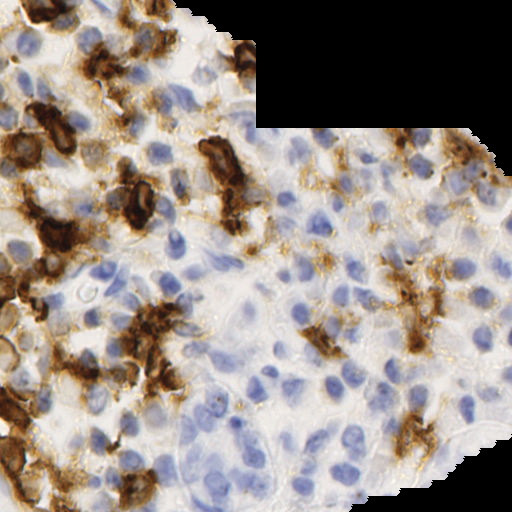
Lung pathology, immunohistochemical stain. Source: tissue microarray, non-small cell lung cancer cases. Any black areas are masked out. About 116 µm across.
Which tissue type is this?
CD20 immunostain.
Immune cells.